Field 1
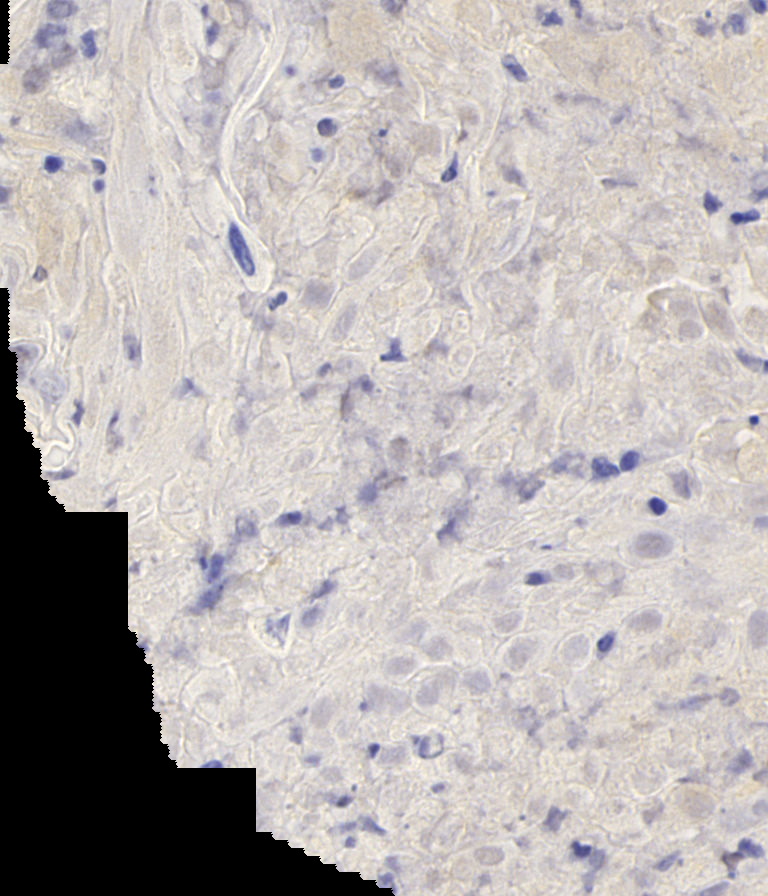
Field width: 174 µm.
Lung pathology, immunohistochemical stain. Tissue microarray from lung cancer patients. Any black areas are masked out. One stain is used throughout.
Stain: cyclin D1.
{"tissue": "necrosis"}
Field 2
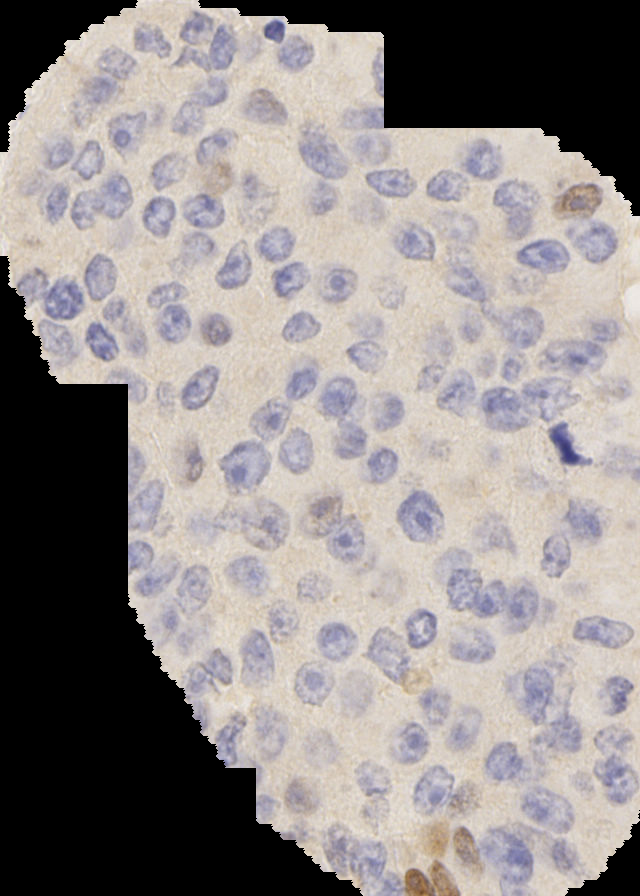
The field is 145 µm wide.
{"tissue": "tumor"}
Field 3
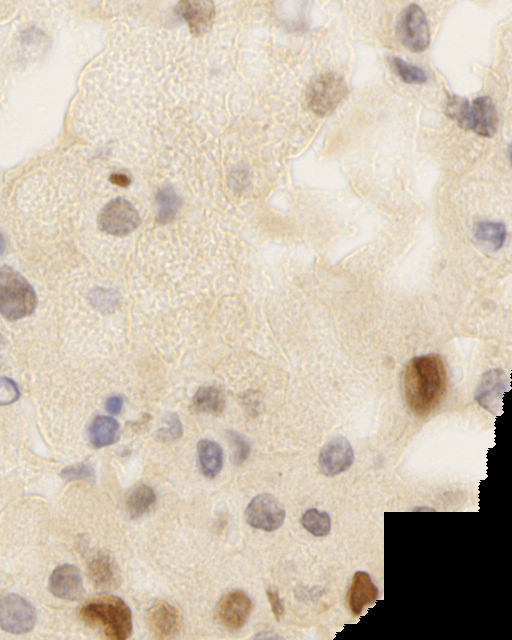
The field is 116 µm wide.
{"tissue": "tumor"}